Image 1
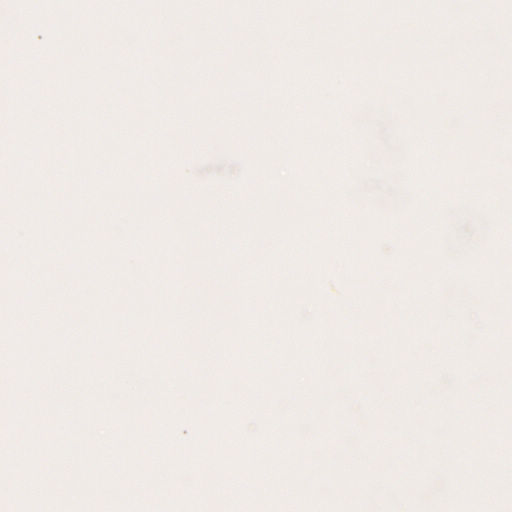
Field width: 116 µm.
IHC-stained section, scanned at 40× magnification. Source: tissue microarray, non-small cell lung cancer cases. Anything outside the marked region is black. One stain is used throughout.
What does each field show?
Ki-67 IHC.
Background.
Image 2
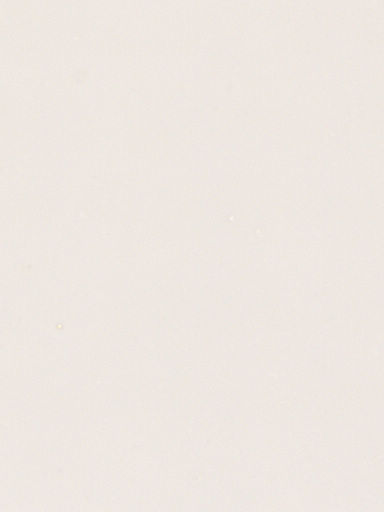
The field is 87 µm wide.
Background.
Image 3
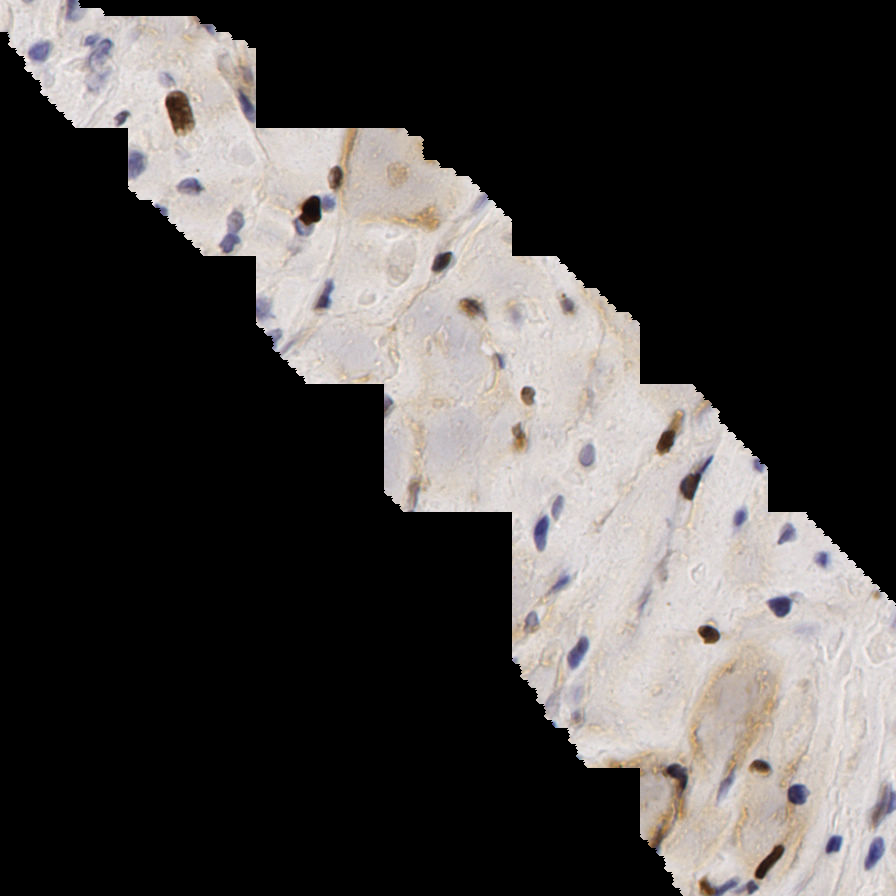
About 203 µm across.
Stroma.